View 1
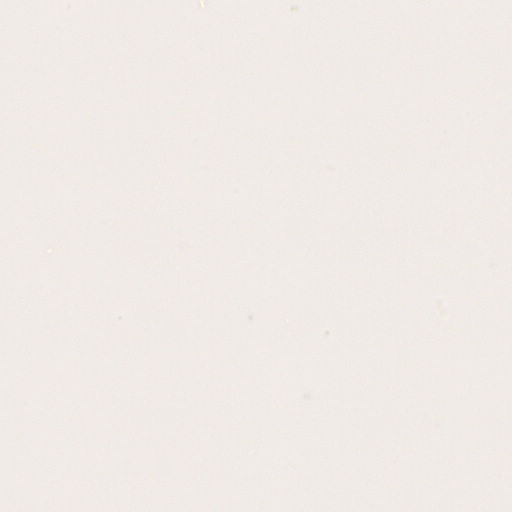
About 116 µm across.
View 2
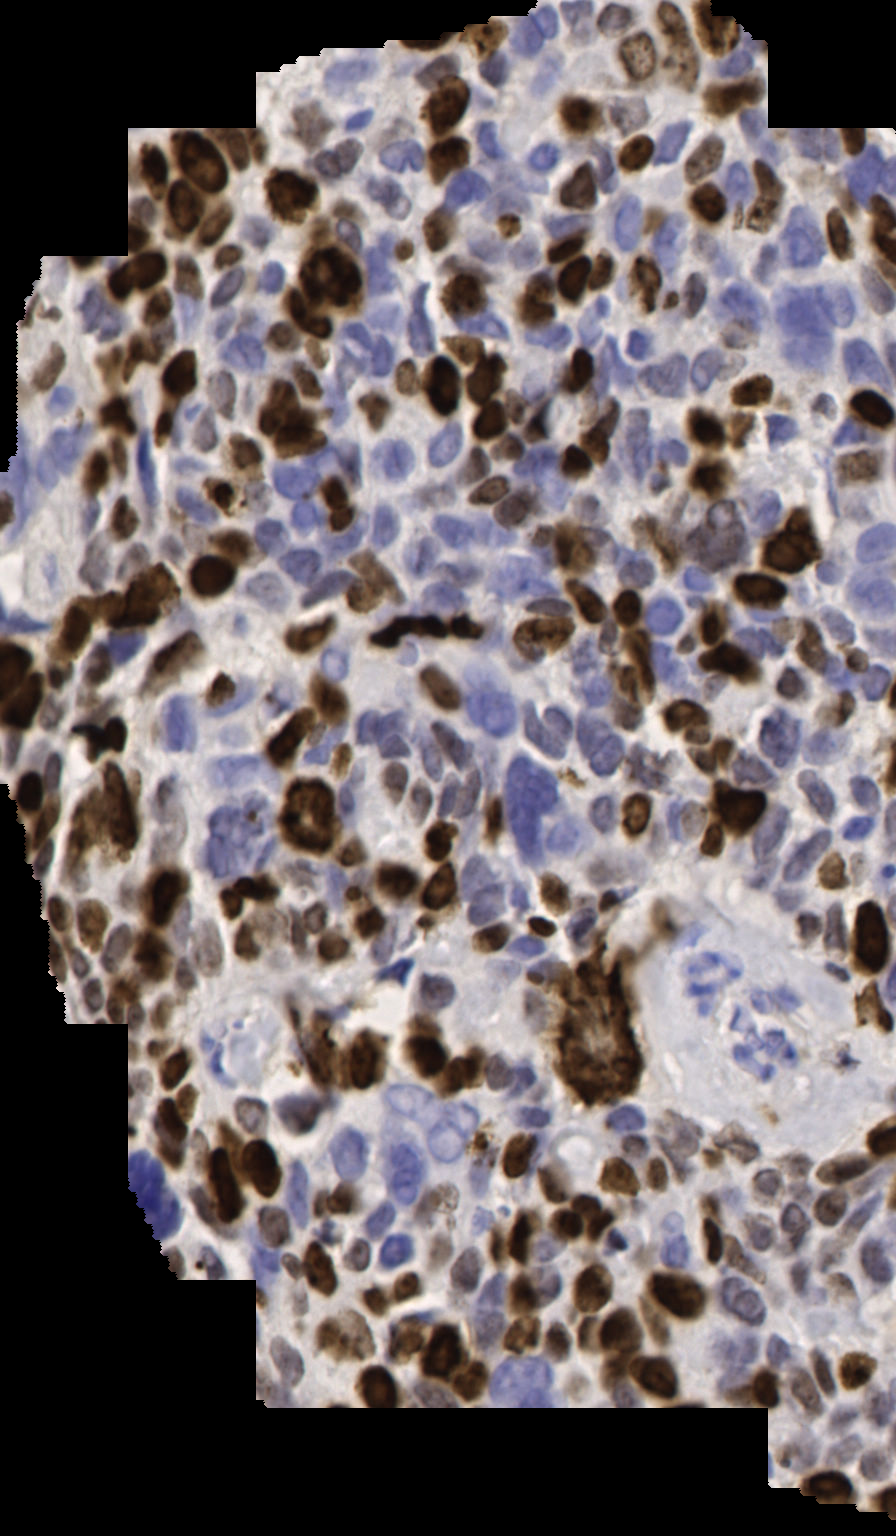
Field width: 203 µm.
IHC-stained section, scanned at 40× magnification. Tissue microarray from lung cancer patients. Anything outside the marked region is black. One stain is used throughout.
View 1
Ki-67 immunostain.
Tissue type: background.
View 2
The region was marked as tumor tissue.